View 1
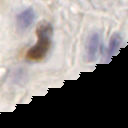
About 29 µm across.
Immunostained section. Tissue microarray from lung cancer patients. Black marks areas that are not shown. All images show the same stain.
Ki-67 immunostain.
{"tissue": "alveoli"}
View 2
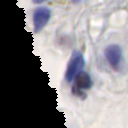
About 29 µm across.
{"tissue": "alveoli"}